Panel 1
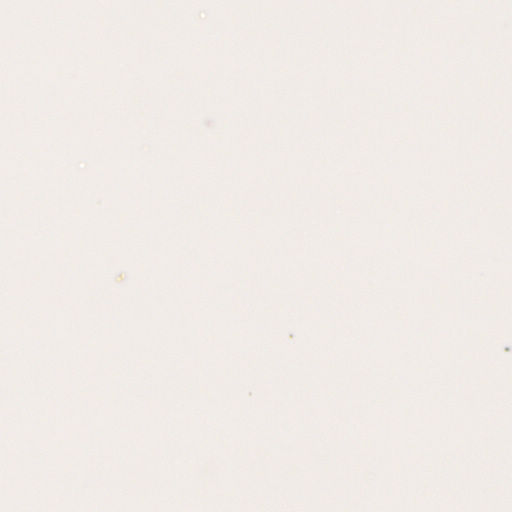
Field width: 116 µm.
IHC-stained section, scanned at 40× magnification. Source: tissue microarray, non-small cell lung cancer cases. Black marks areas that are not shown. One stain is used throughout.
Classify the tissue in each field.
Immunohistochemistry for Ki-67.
Background.
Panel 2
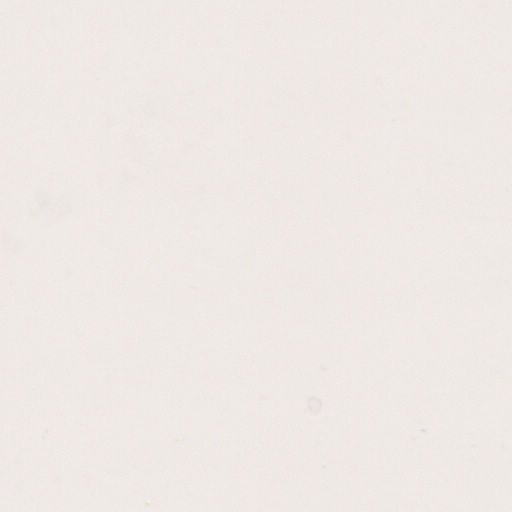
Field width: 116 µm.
Background.
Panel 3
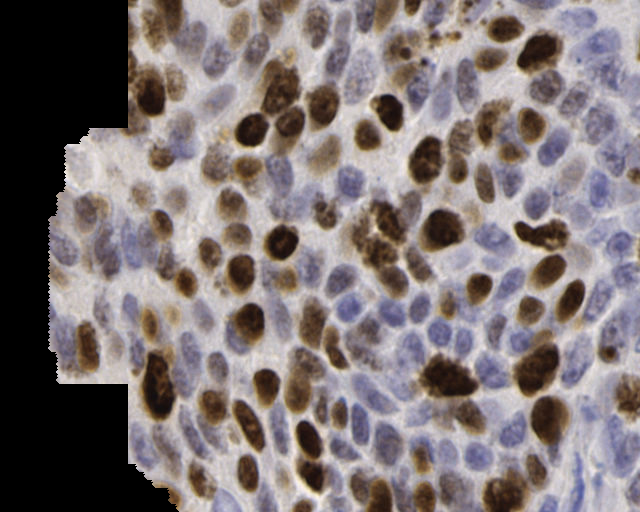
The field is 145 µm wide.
Tumor.